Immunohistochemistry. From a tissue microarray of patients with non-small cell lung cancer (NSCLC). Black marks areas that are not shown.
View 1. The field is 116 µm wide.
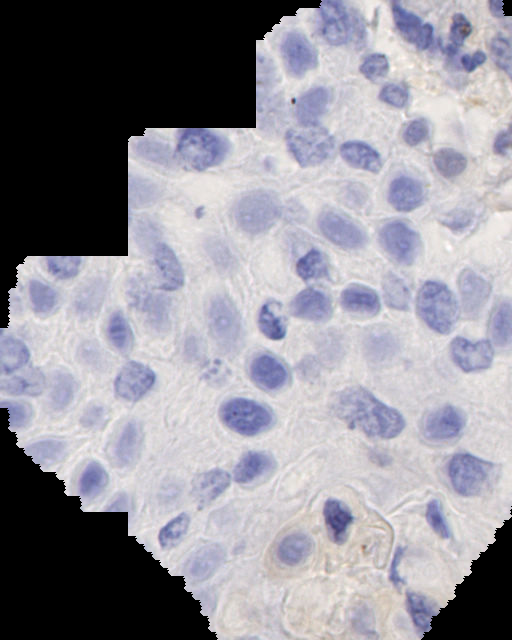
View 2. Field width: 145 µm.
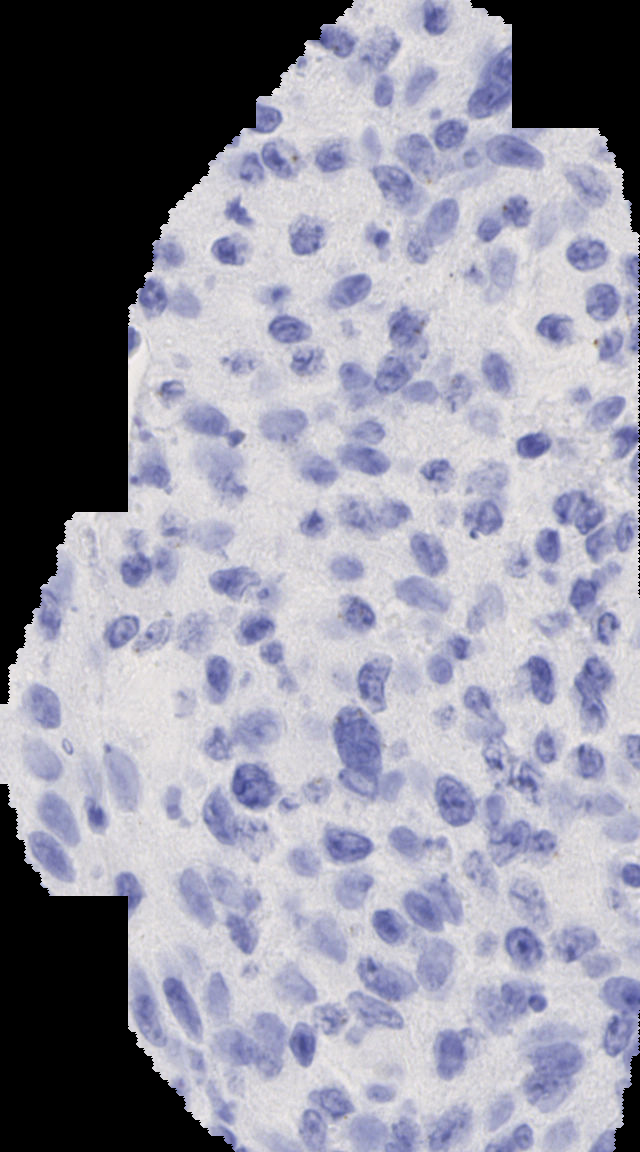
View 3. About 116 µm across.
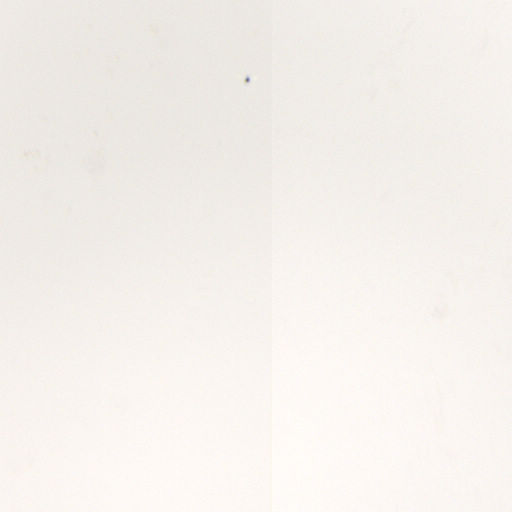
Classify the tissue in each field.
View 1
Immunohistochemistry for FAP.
Tumor.
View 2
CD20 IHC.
Tumor.
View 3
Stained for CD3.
Background.